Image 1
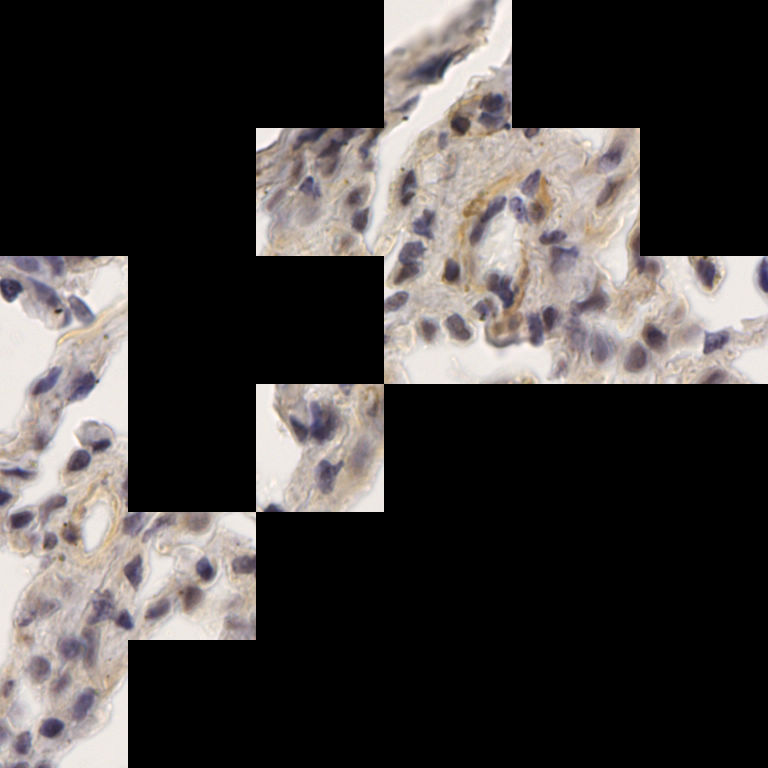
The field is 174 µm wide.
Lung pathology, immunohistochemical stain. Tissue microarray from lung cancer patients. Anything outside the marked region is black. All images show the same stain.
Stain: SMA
Tissue: alveoli
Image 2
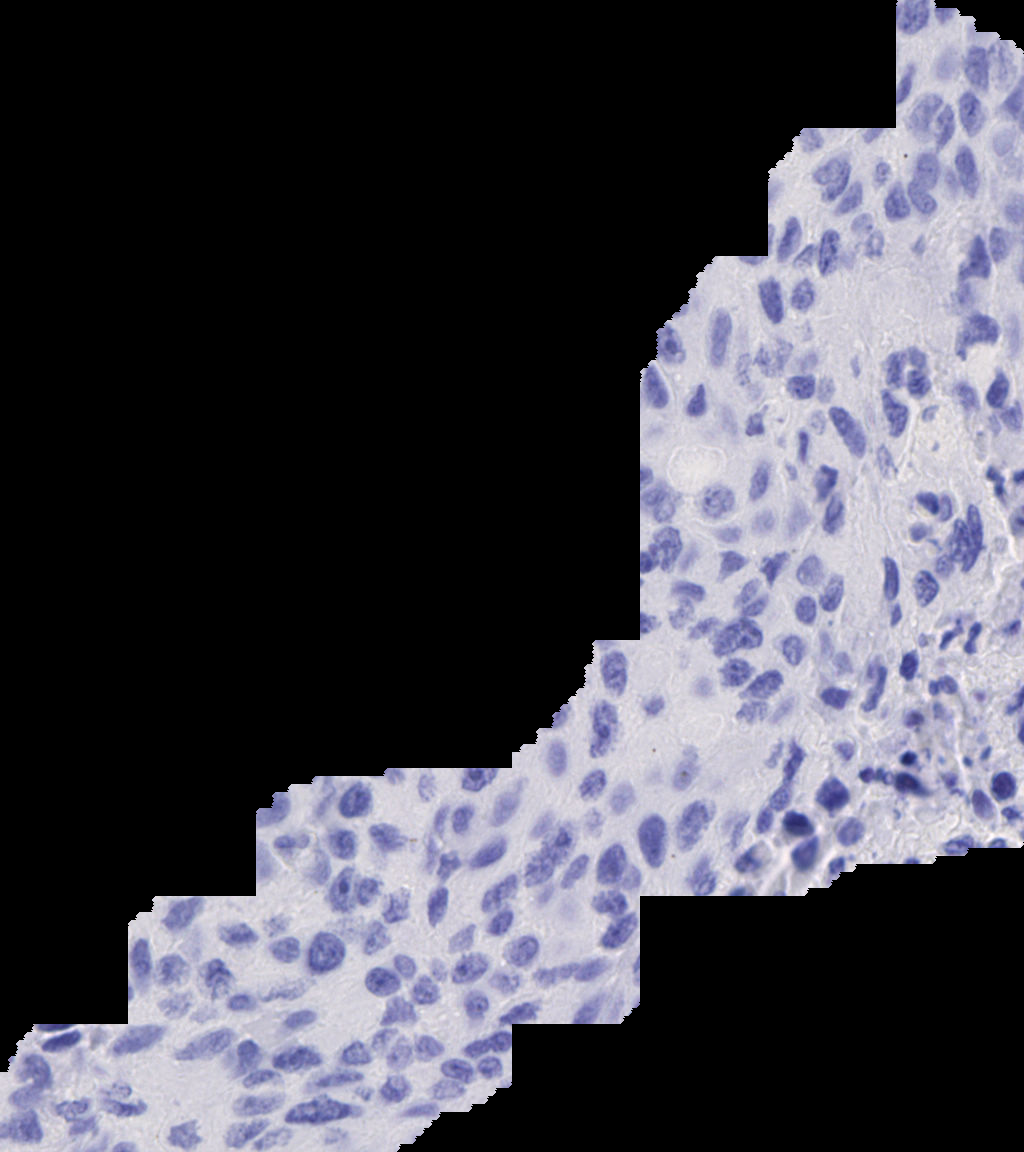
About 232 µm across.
Tissue: tumor